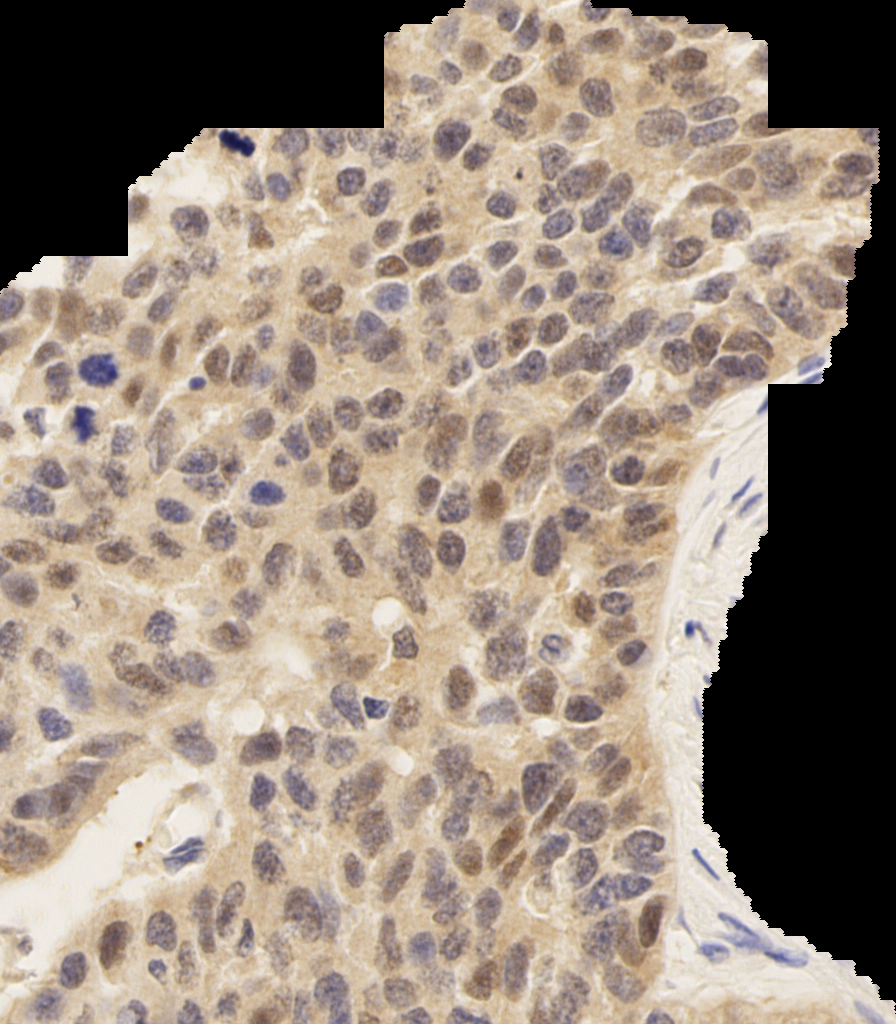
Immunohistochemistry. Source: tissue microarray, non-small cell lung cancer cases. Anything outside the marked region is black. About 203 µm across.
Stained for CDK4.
Predominantly tumor tissue.